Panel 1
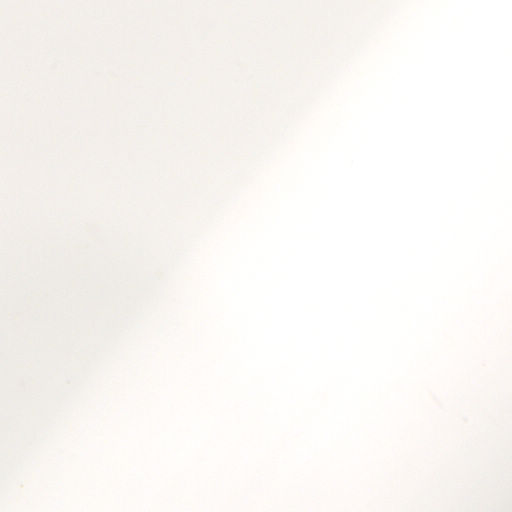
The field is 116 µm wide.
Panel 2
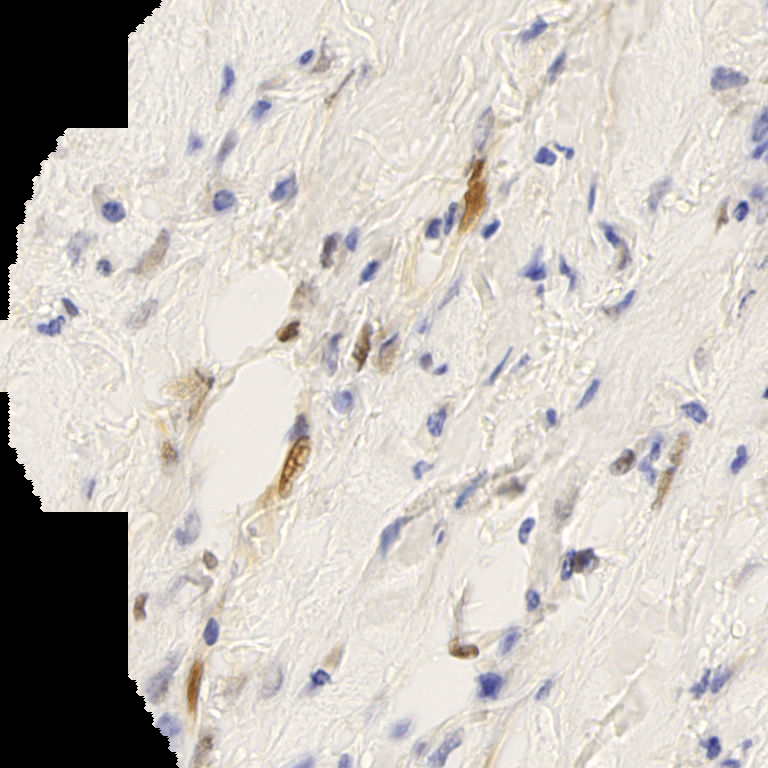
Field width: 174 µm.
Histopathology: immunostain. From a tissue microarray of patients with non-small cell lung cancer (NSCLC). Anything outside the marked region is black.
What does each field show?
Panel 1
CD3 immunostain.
Background.
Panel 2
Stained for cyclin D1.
Stroma.